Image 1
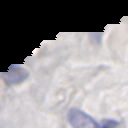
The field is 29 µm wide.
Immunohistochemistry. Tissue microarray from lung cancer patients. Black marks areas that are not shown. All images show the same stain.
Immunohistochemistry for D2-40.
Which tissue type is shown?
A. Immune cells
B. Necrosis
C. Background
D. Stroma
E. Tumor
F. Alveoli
F. Alveoli
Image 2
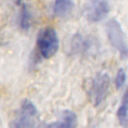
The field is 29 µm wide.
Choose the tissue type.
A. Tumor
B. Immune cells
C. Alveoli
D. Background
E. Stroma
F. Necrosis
C. Alveoli